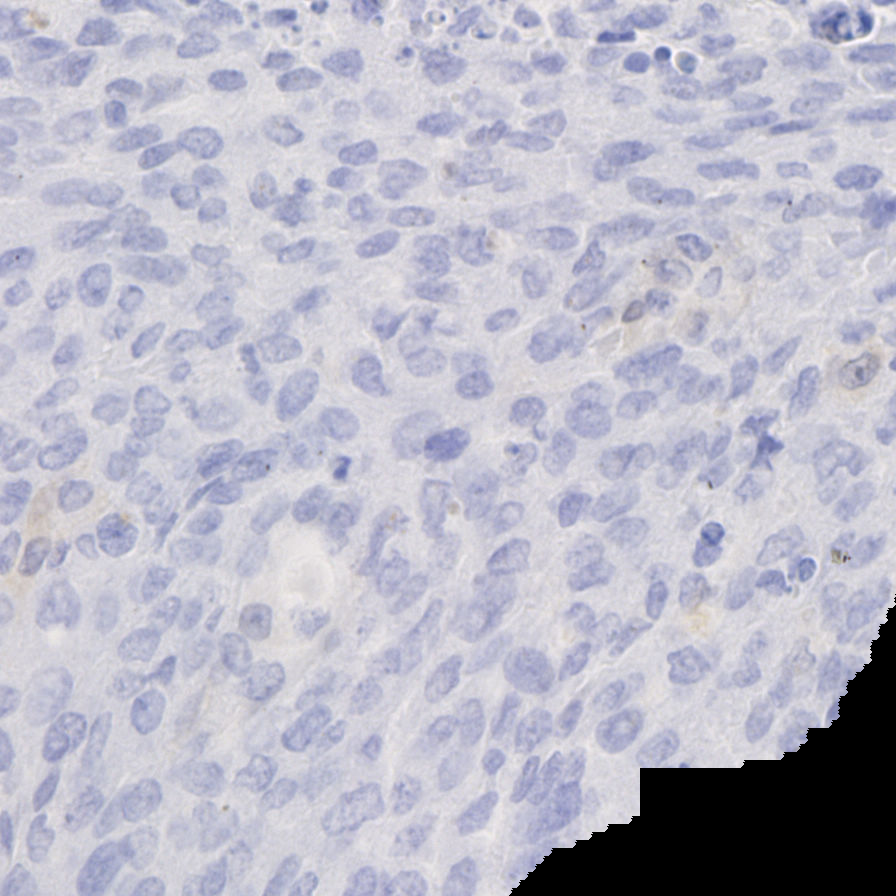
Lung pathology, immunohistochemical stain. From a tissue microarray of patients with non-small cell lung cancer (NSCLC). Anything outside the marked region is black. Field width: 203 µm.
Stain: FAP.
Tissue type: tumor tissue.